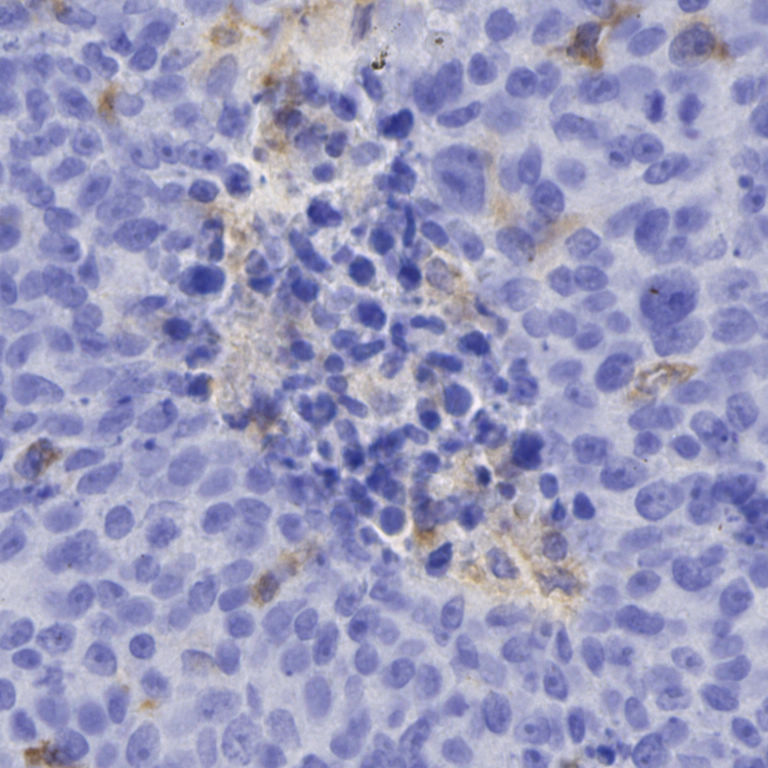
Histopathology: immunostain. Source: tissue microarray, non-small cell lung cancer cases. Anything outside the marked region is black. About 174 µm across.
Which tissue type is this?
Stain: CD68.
Tumor cells.